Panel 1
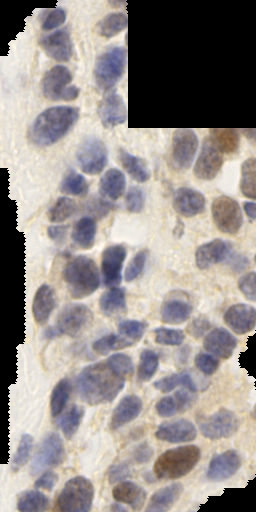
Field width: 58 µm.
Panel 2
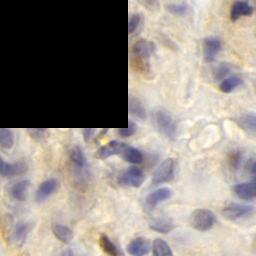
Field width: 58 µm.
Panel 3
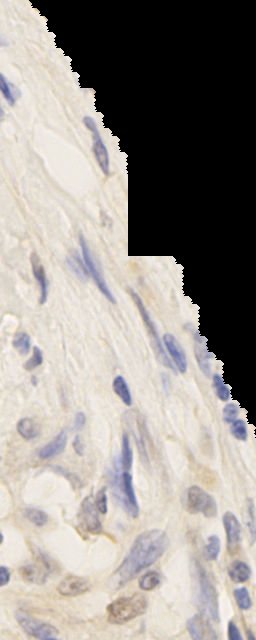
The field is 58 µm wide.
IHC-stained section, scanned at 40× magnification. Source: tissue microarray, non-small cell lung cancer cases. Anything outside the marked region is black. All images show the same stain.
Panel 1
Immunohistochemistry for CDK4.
Tissue type: tumor tissue.
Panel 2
Alveoli.
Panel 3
The region was marked as stromal tissue.